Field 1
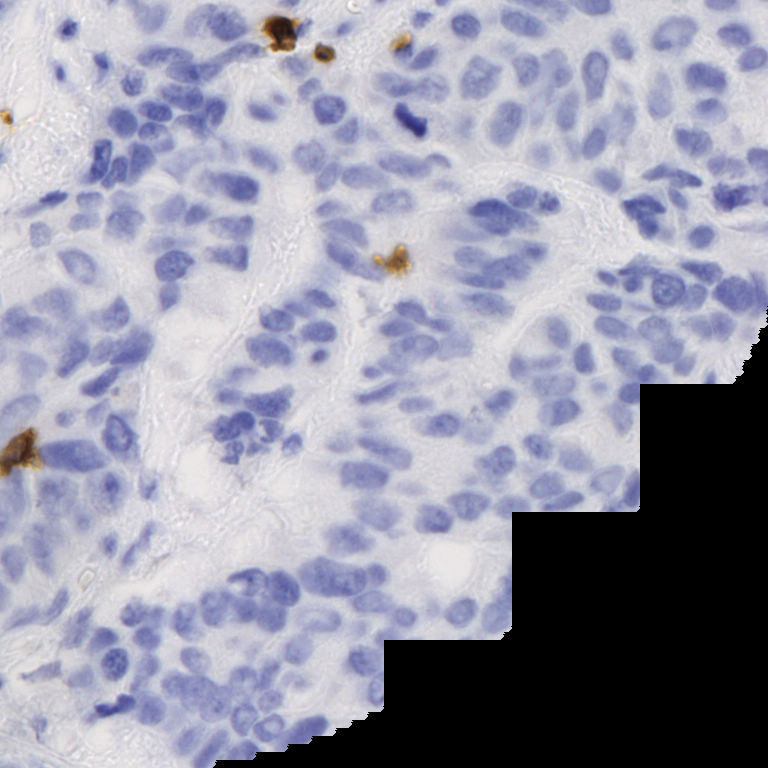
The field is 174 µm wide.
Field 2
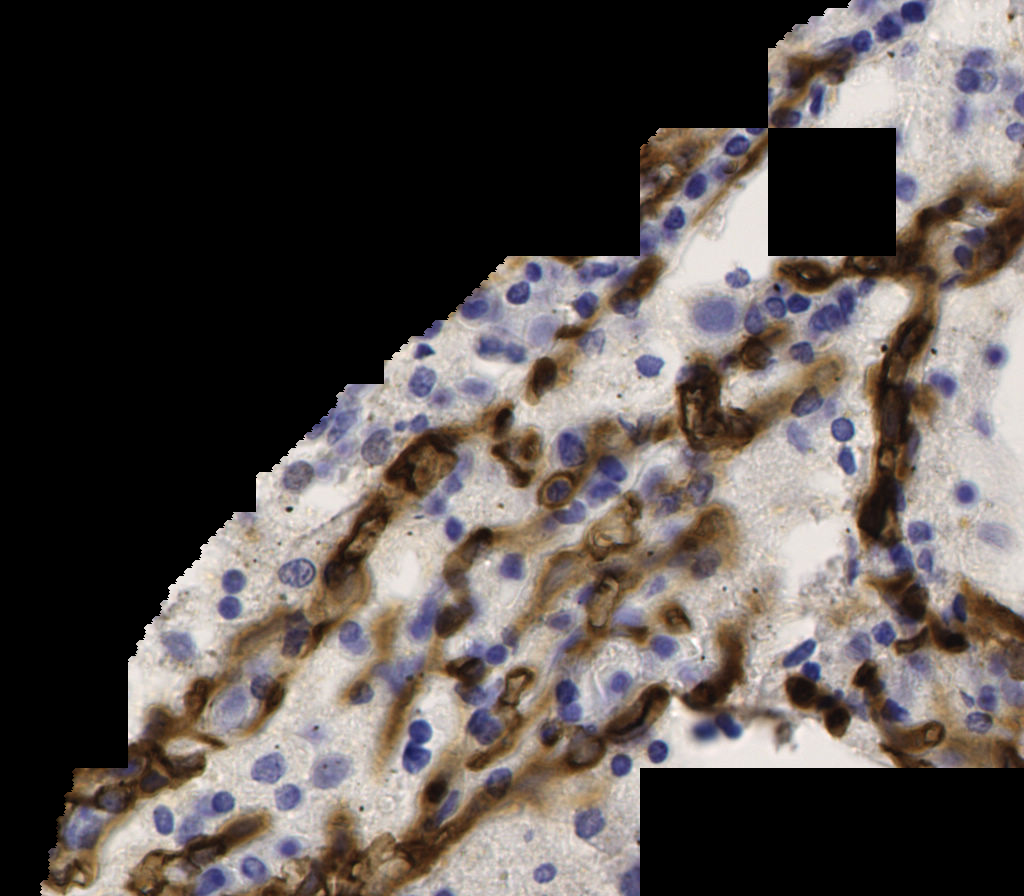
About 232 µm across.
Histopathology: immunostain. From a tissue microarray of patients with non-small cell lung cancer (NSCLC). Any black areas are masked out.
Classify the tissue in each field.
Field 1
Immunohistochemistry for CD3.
Tumor.
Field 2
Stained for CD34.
Alveolar tissue.